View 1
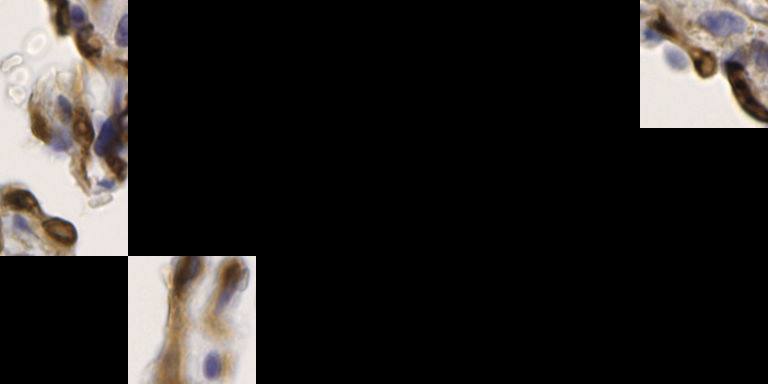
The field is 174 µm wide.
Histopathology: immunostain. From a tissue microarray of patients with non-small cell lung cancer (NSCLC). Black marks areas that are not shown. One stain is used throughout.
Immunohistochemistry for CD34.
This field shows alveoli.
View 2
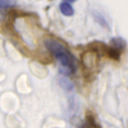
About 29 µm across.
The region was marked as alveoli.
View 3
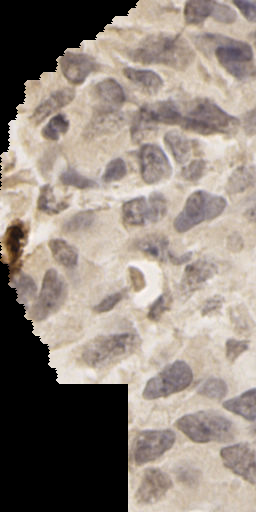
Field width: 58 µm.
The field consists mainly of tumor cells.
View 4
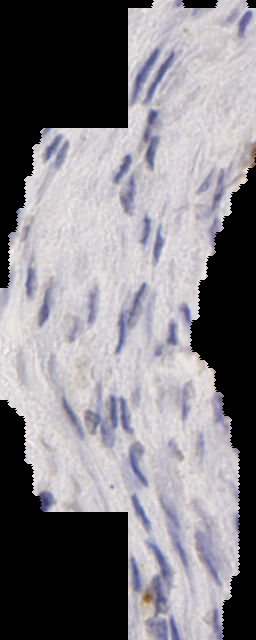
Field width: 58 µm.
Stroma.
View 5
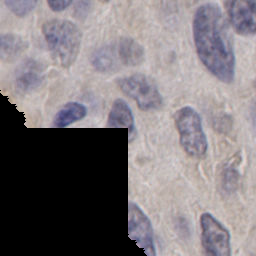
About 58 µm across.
Predominantly tumor cells.